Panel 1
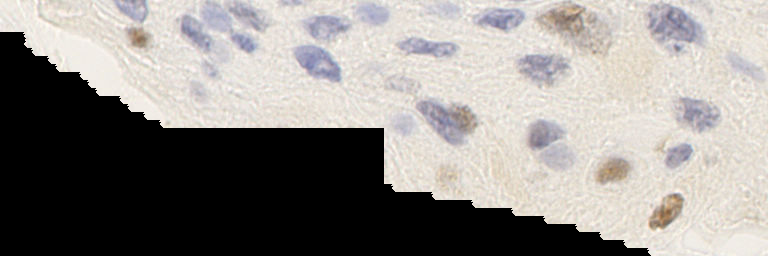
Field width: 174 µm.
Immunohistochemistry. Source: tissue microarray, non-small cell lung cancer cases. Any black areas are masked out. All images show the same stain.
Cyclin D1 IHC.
Tissue type: tumor cells.
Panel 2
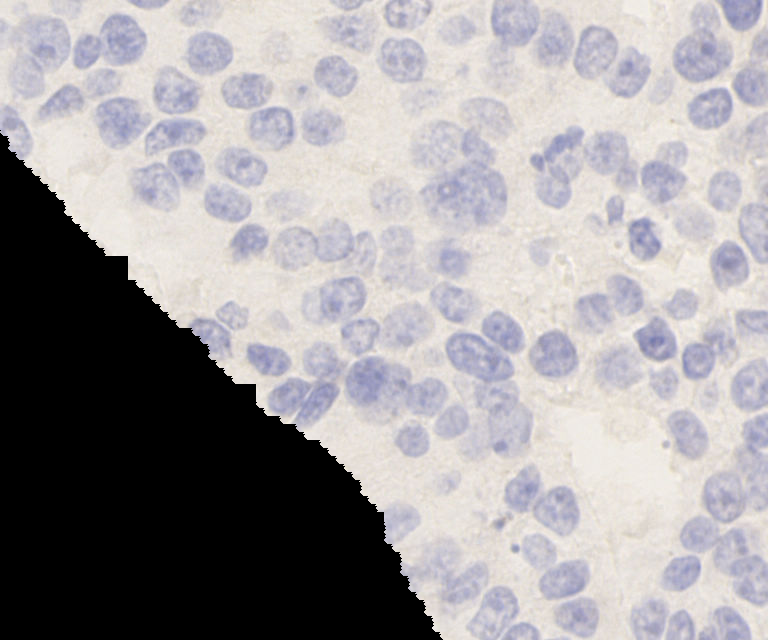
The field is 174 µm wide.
Tissue type: tumor cells.
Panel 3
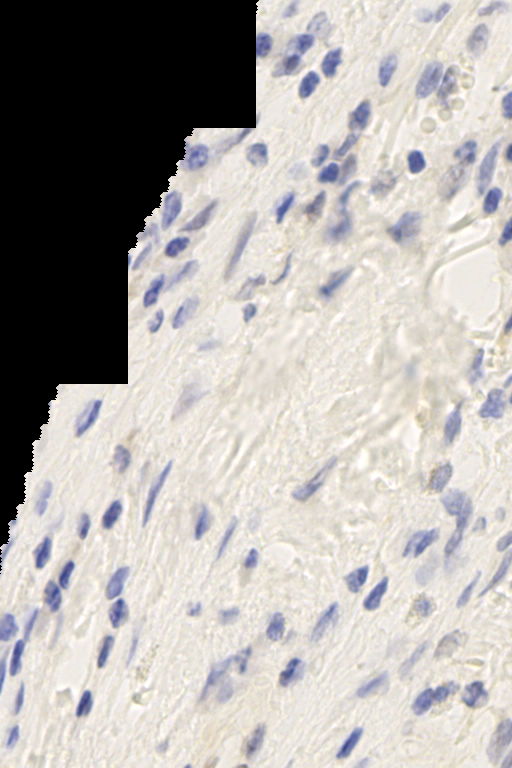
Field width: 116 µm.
The region was marked as stromal tissue.